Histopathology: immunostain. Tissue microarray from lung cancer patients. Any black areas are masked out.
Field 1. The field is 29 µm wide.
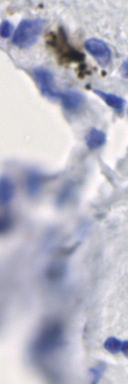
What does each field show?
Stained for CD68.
Alveolar tissue.
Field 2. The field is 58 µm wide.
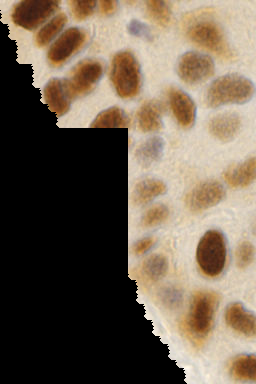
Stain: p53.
Tumor cells.
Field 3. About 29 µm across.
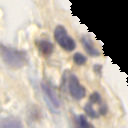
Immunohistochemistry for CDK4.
Alveolar tissue.